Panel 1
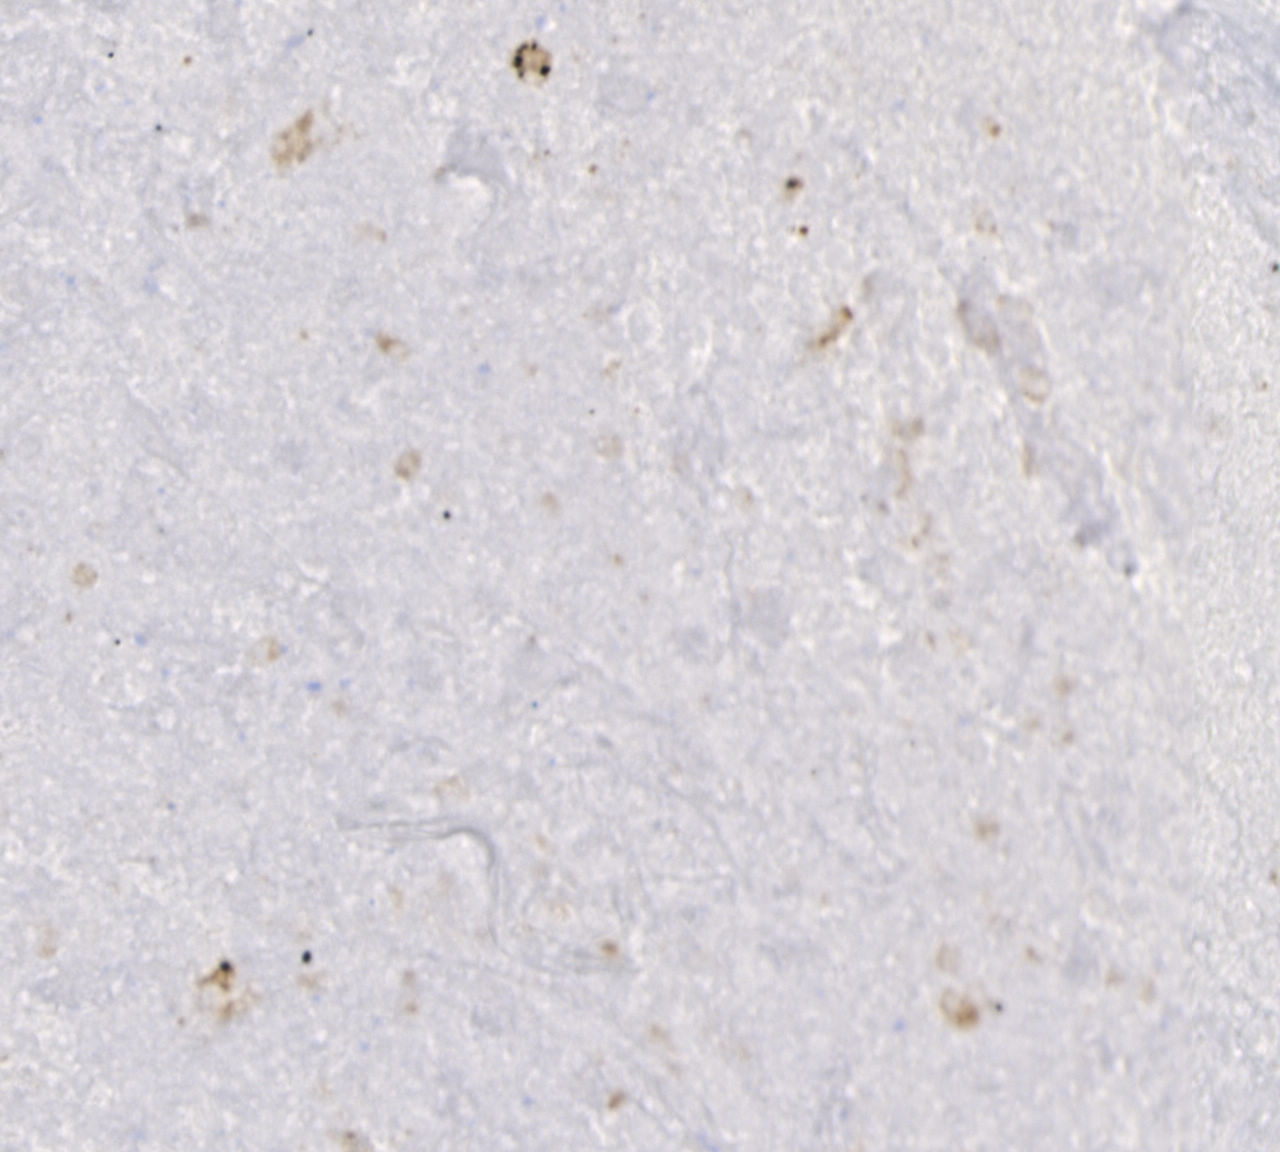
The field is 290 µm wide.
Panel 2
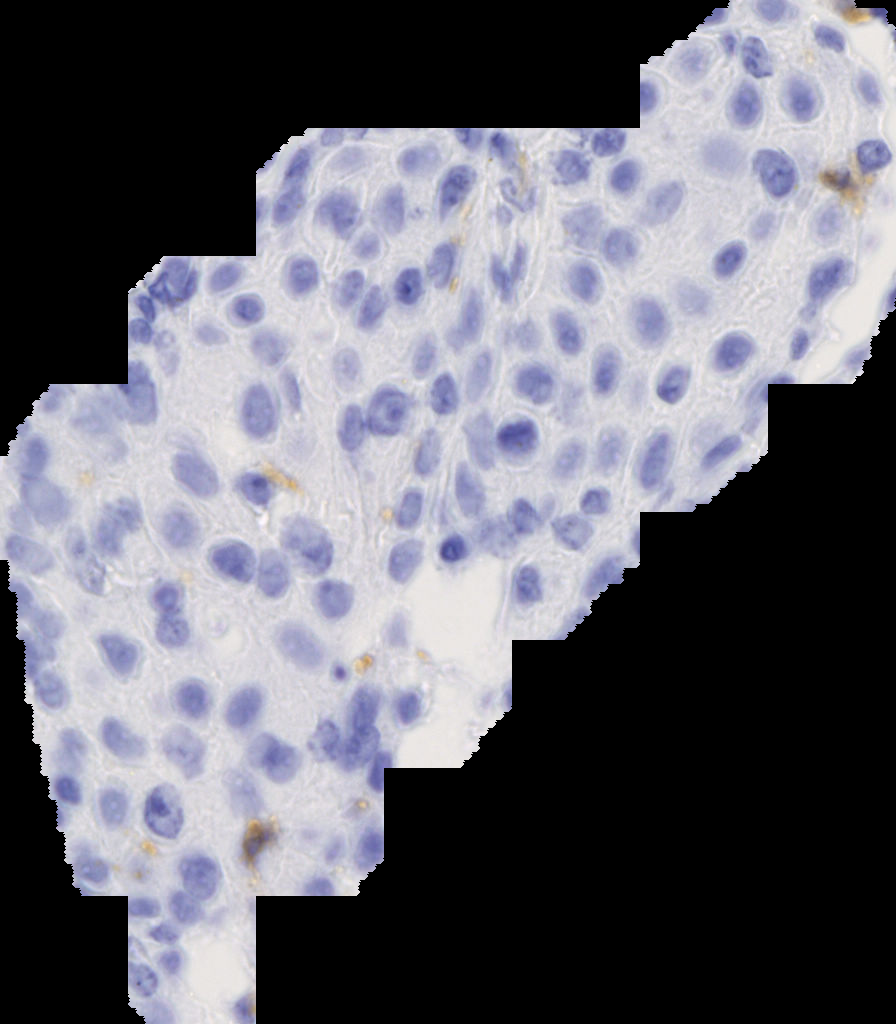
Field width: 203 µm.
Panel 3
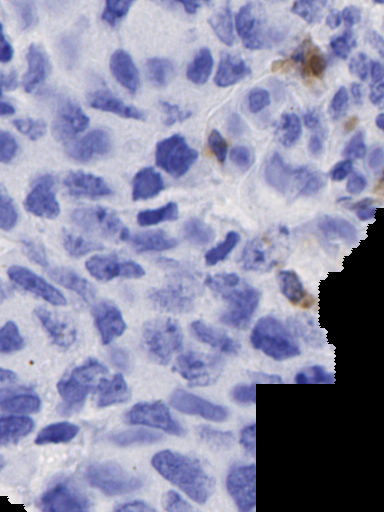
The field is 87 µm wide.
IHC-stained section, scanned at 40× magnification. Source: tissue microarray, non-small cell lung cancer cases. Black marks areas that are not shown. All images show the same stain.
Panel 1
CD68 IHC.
Tissue type: necrosis.
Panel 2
Tissue type: tumor.
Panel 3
This field shows tumor.